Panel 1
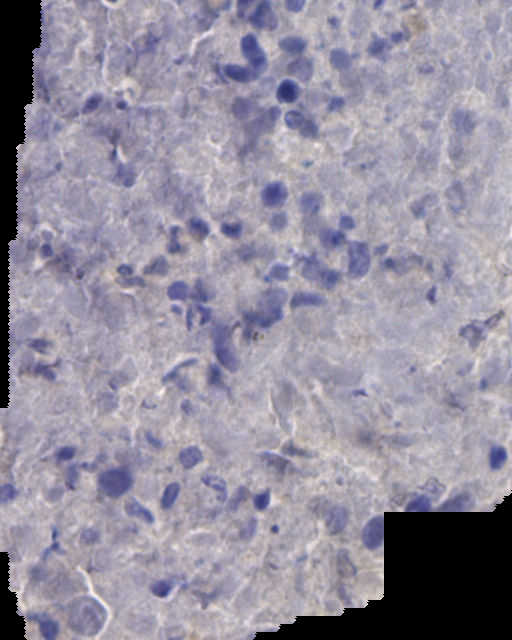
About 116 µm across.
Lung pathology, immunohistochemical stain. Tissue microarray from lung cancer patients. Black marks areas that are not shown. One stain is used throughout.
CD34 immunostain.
The region was marked as necrotic tissue.
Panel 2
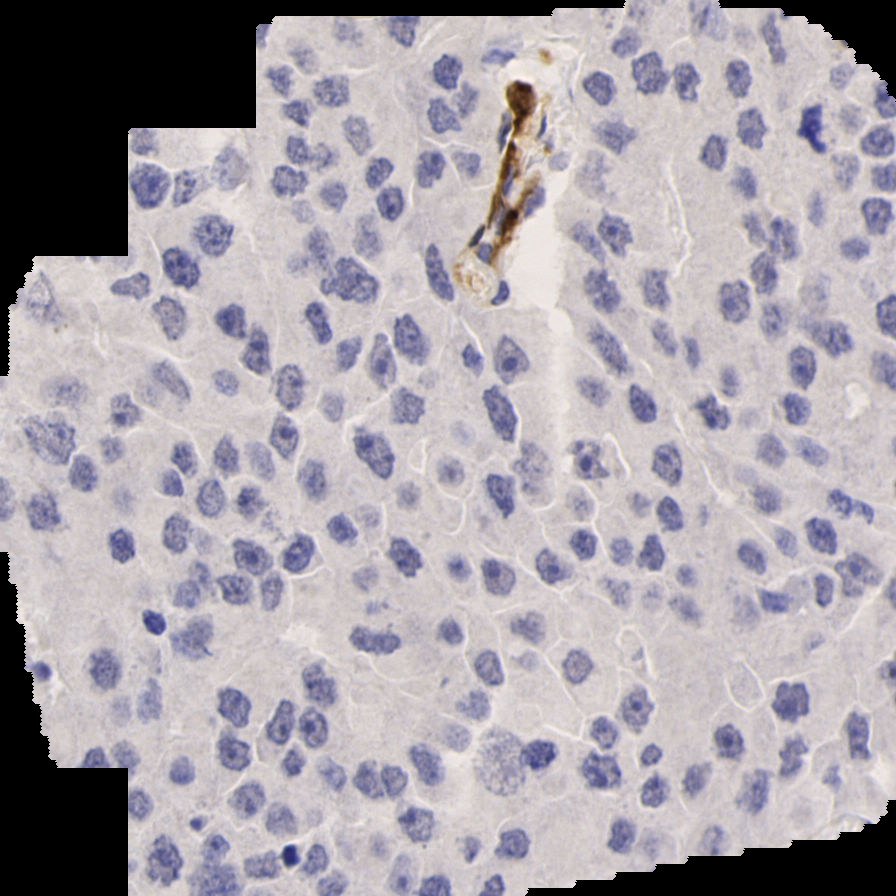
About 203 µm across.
Tissue type: tumor cells.
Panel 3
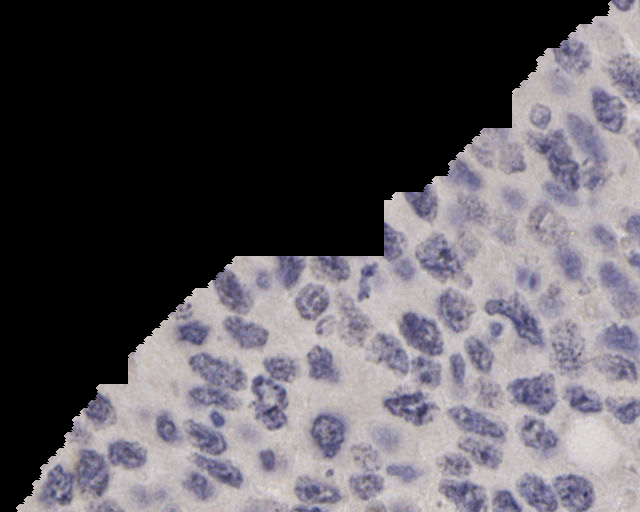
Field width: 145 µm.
The field consists mainly of tumor cells.